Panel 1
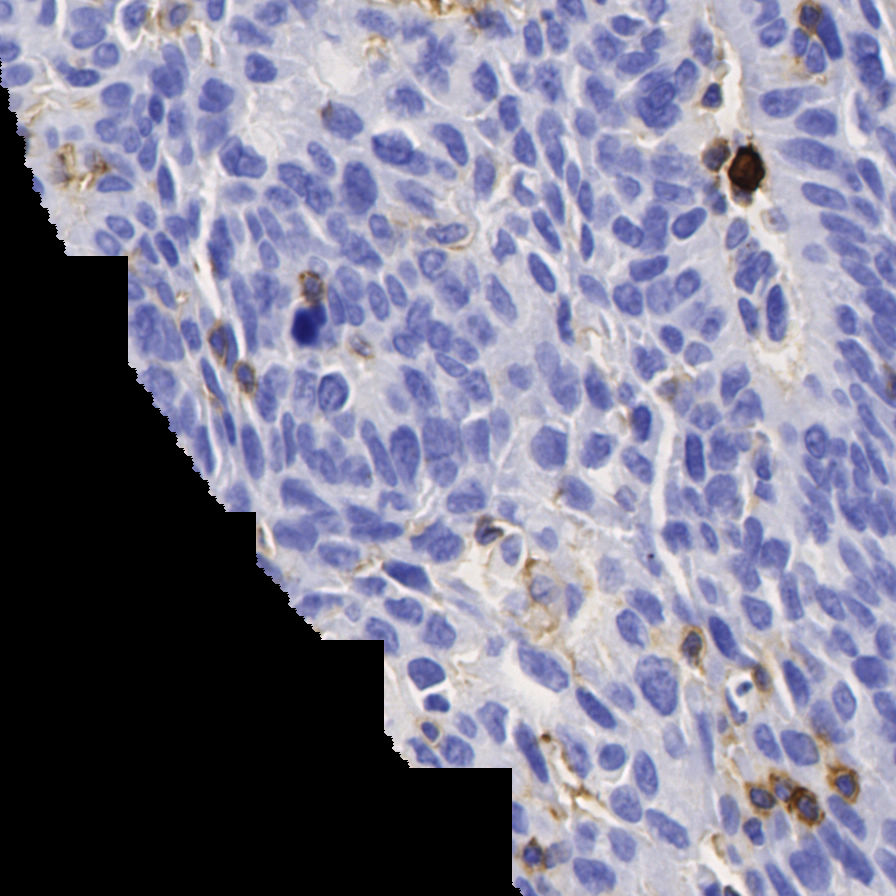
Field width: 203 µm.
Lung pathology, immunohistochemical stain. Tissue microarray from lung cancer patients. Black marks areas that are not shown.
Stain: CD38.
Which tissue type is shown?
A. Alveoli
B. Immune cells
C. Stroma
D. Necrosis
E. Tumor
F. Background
E. Tumor
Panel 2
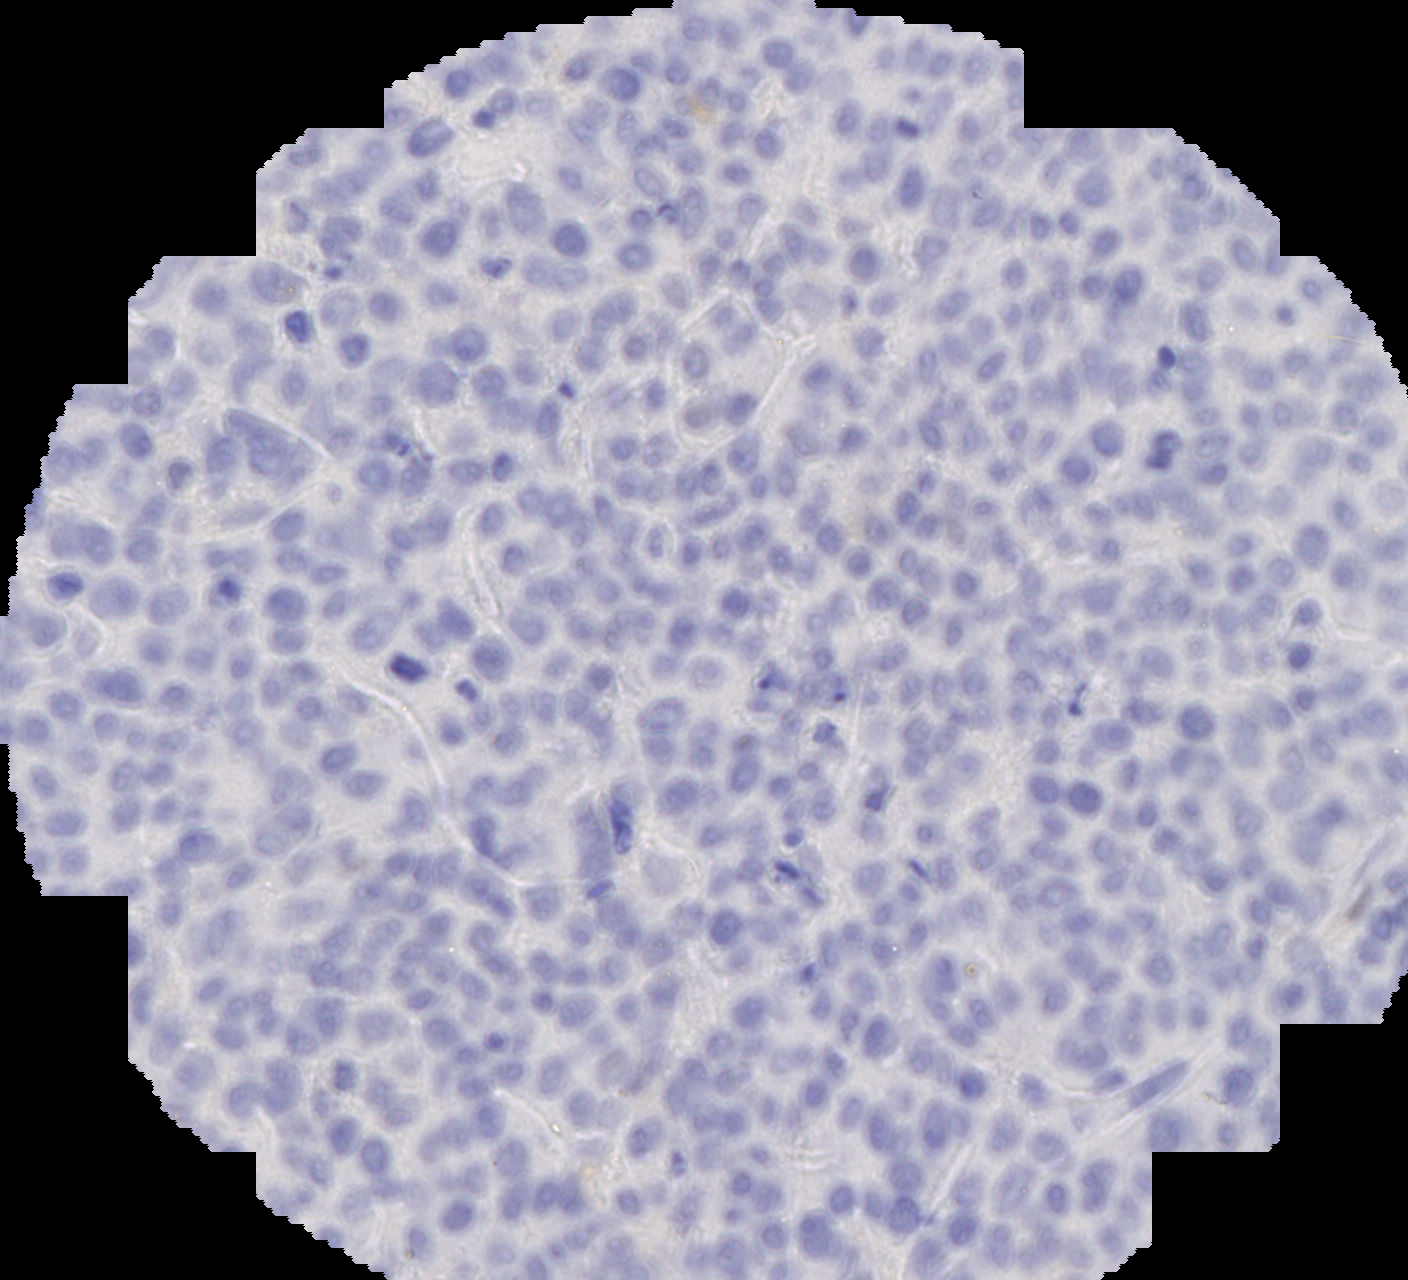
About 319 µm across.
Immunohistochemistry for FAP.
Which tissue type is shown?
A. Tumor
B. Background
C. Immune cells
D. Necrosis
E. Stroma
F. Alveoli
A. Tumor